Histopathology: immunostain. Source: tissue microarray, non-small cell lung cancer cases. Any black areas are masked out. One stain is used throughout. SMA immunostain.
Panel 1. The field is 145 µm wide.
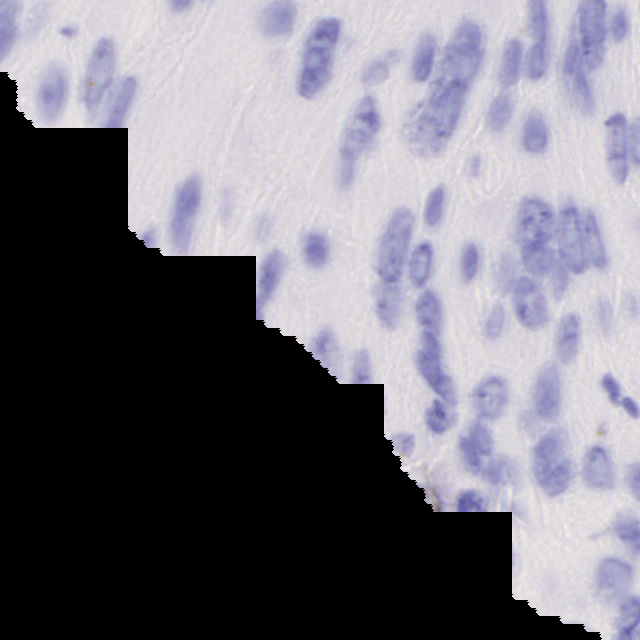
Predominantly tumor tissue.
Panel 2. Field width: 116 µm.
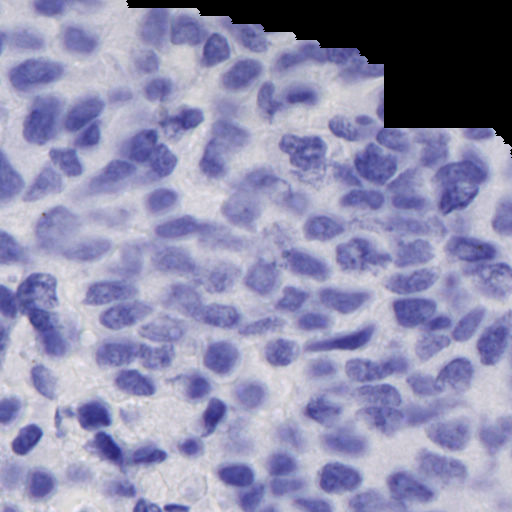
Tumor tissue.